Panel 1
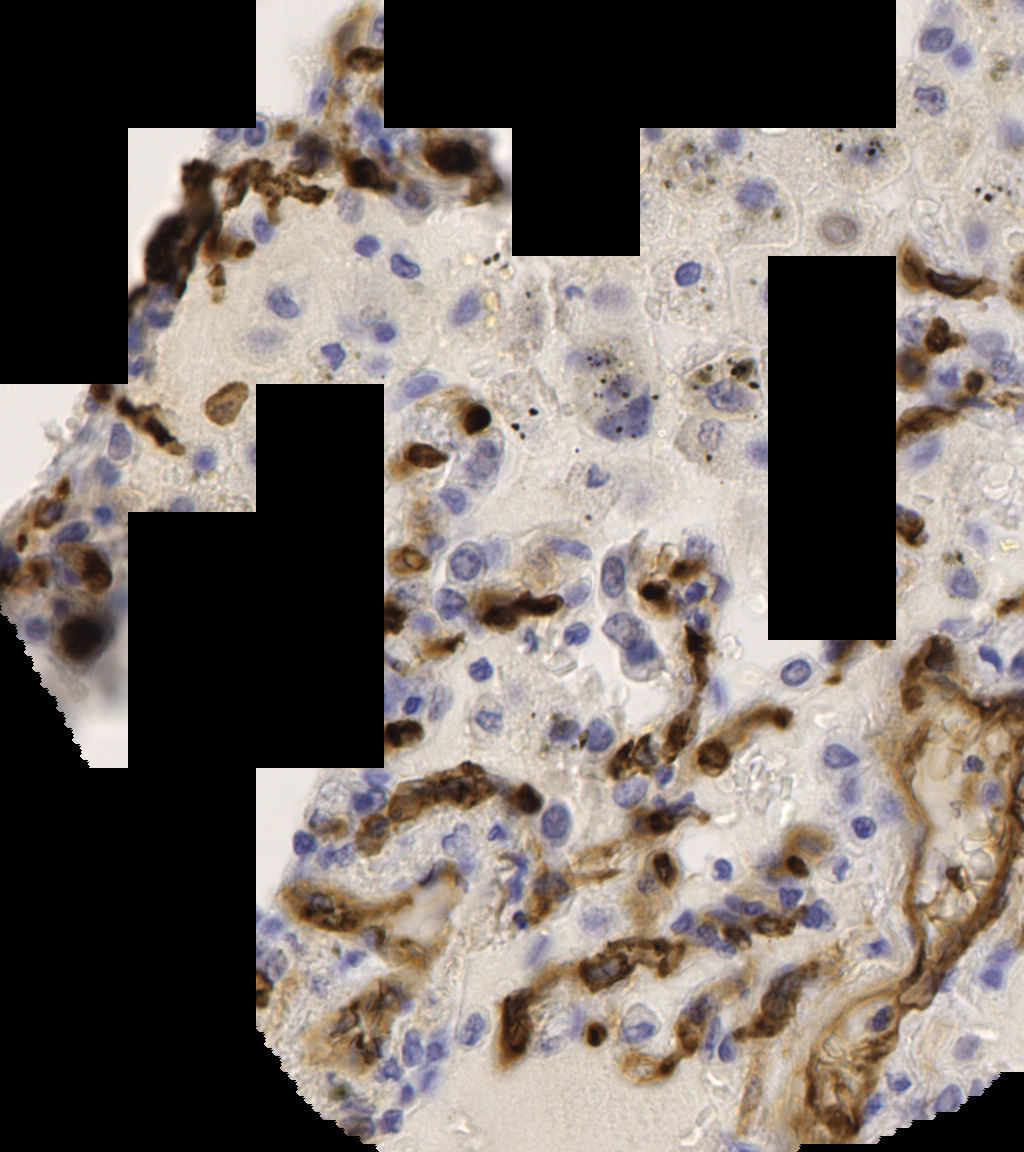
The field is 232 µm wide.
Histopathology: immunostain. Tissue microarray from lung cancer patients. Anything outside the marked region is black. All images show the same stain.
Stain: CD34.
This field shows alveolar tissue.
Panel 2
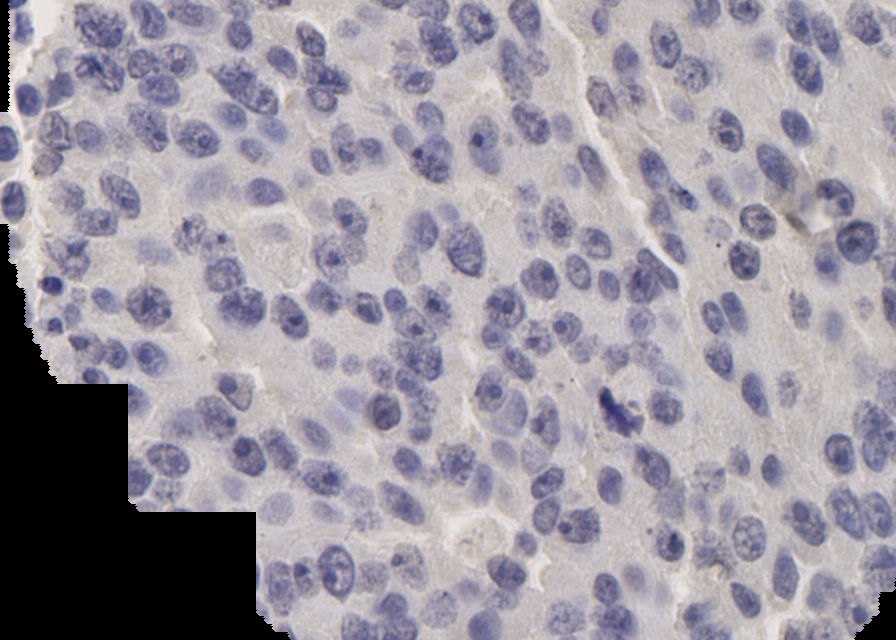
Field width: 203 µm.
Predominantly tumor.
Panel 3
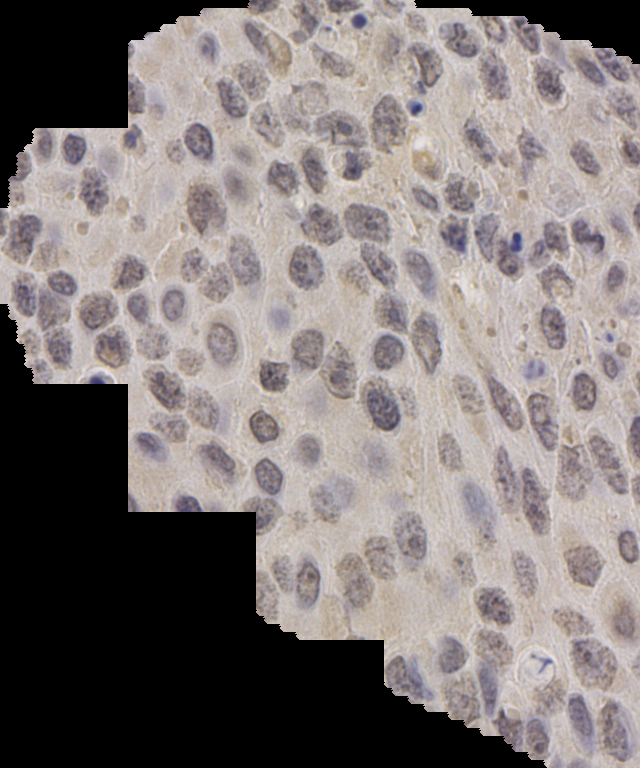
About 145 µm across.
Predominantly tumor.
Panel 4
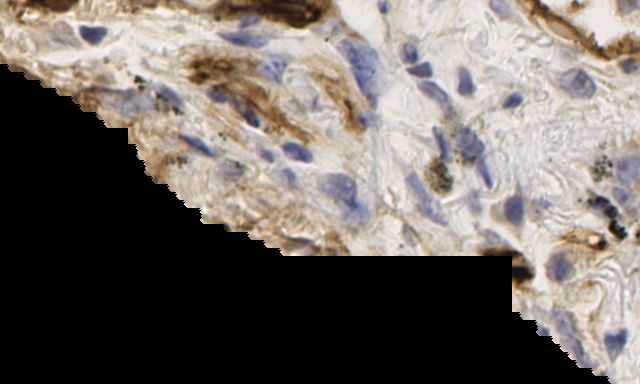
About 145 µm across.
The region was marked as stroma.